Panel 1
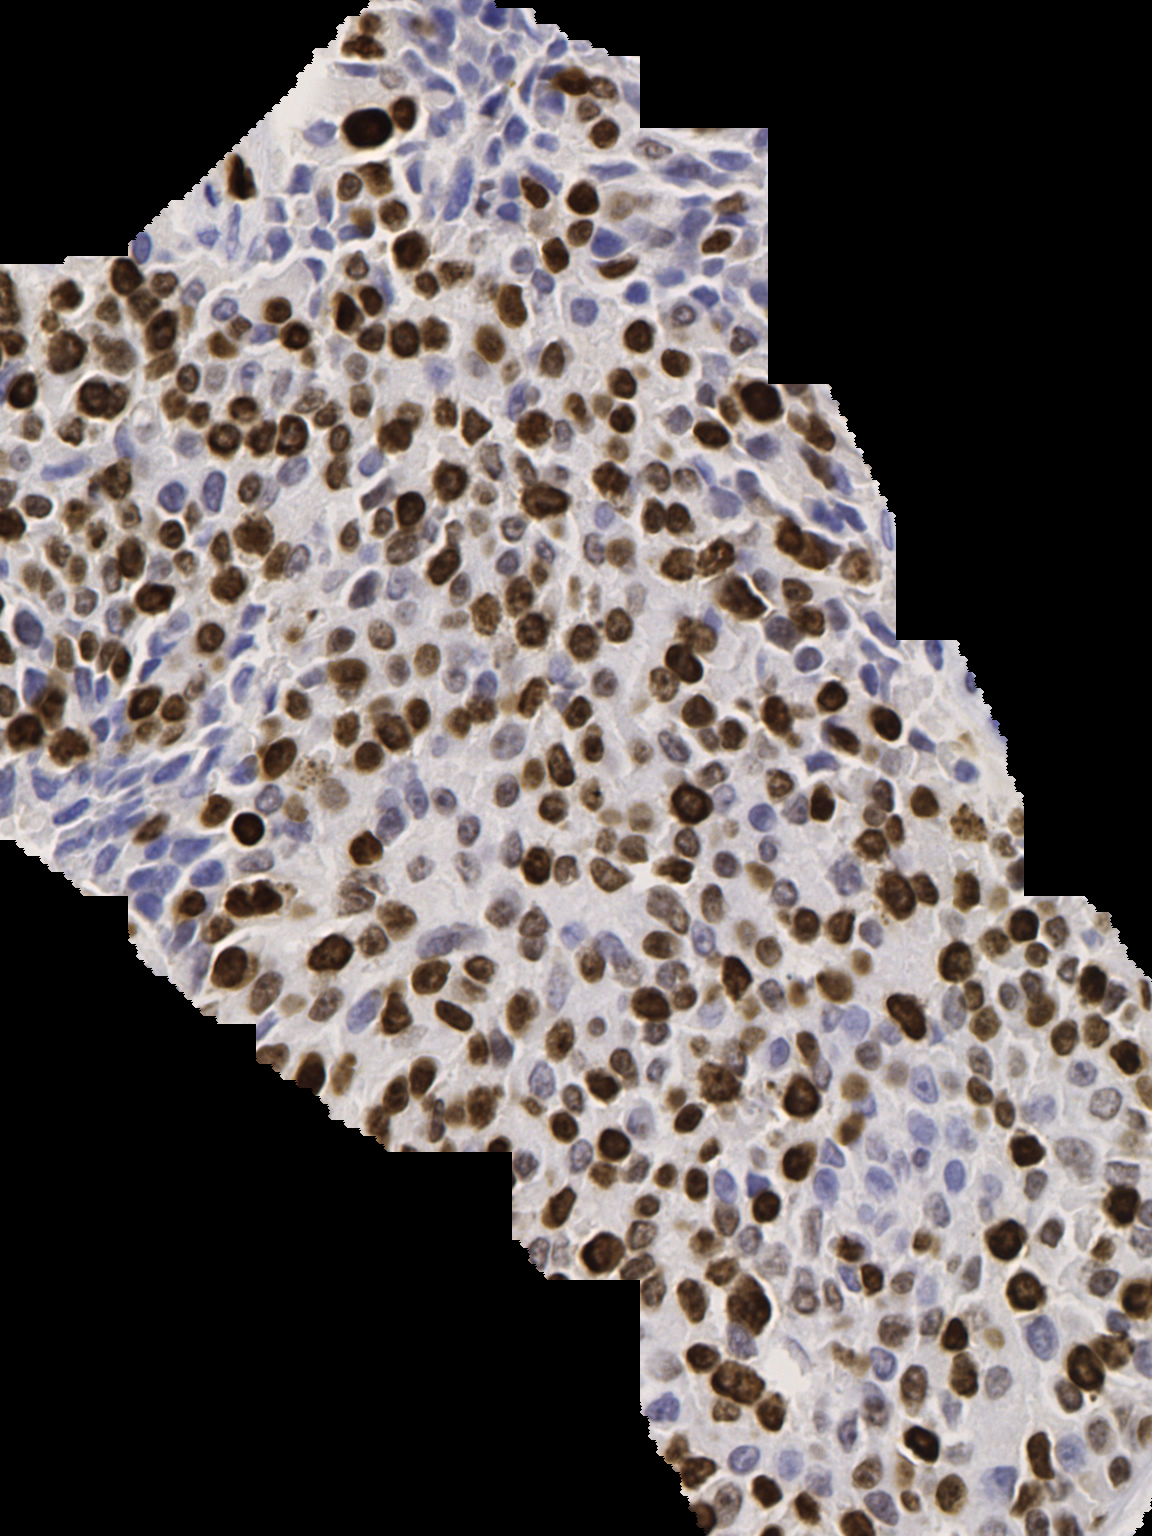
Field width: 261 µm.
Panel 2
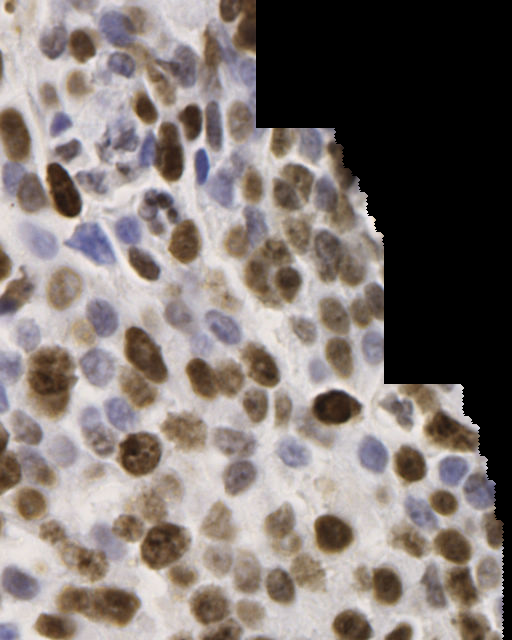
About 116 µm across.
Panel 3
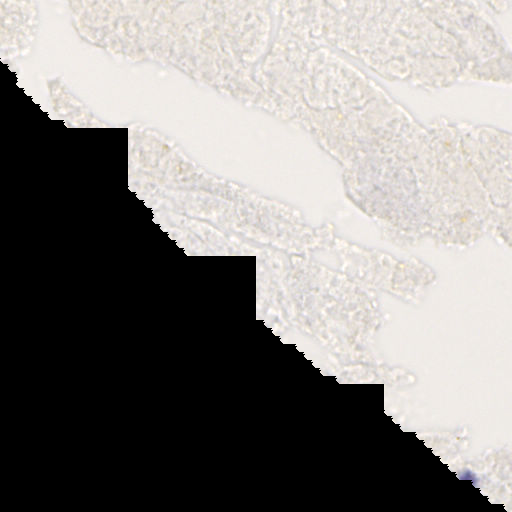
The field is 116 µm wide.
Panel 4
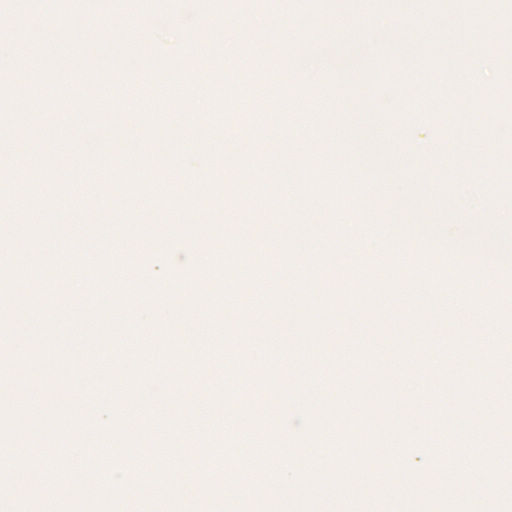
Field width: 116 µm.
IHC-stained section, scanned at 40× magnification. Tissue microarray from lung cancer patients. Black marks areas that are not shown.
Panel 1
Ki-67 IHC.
Predominantly tumor tissue.
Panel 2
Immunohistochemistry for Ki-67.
Tissue type: tumor tissue.
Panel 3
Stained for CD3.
Necrotic tissue.
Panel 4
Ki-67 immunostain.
Tissue type: background.